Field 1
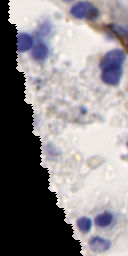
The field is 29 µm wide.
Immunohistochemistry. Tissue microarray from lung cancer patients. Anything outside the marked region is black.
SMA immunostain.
This field shows alveolar tissue.
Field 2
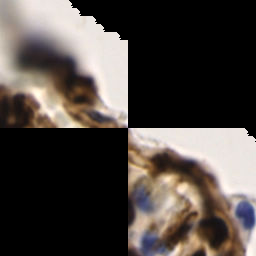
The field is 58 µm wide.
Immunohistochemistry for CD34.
The field consists mainly of alveolar tissue.
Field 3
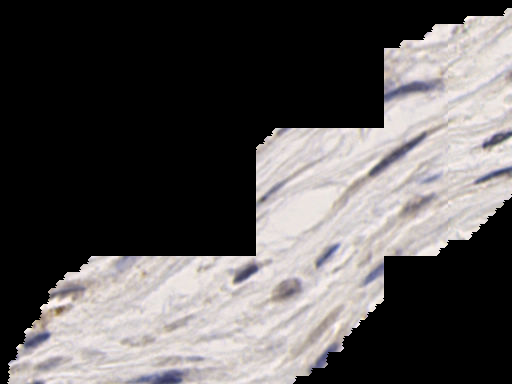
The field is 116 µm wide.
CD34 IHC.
Predominantly stromal tissue.